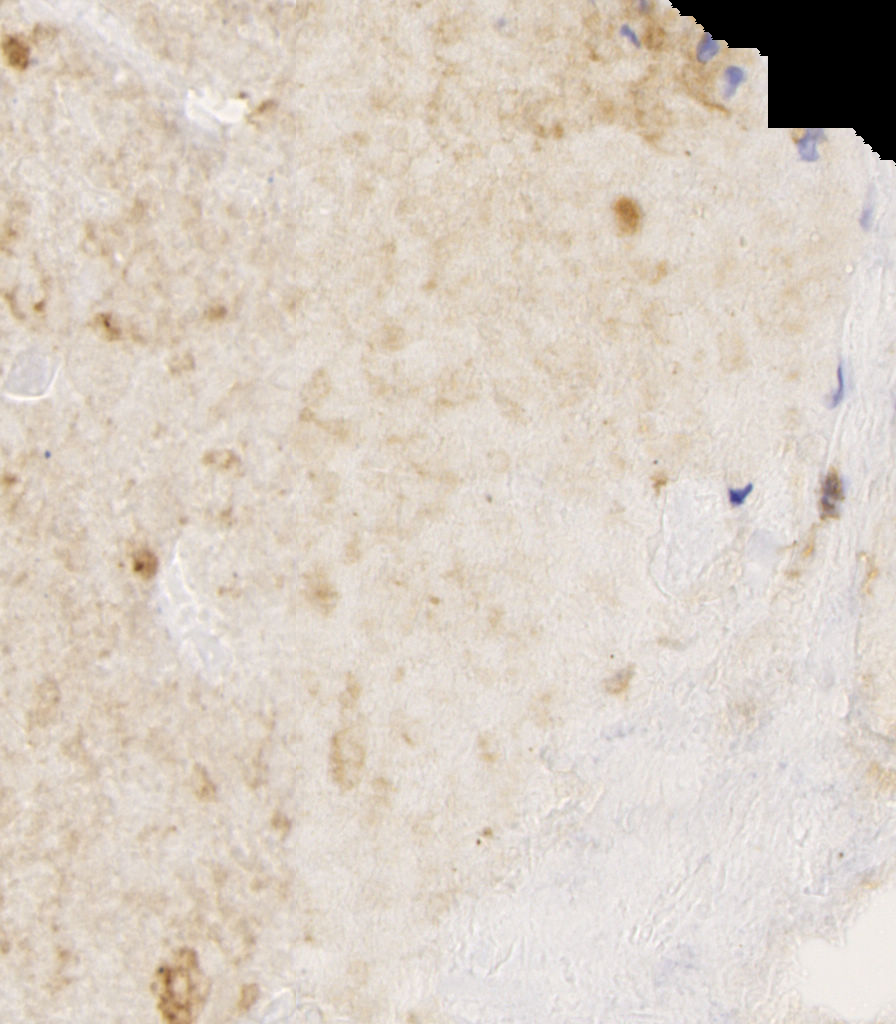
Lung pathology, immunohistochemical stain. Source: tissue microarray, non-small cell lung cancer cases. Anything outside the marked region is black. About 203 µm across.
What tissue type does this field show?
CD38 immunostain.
Necrotic tissue.